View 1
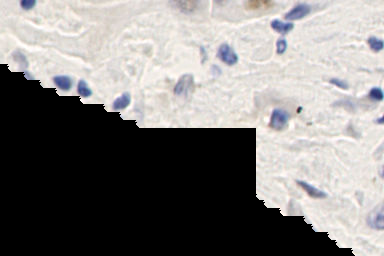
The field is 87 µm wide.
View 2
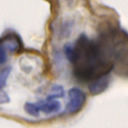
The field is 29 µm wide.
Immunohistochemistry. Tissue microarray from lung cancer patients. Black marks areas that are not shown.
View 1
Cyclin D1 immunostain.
{"tissue": "stroma"}
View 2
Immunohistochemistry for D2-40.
{"tissue": "alveoli"}